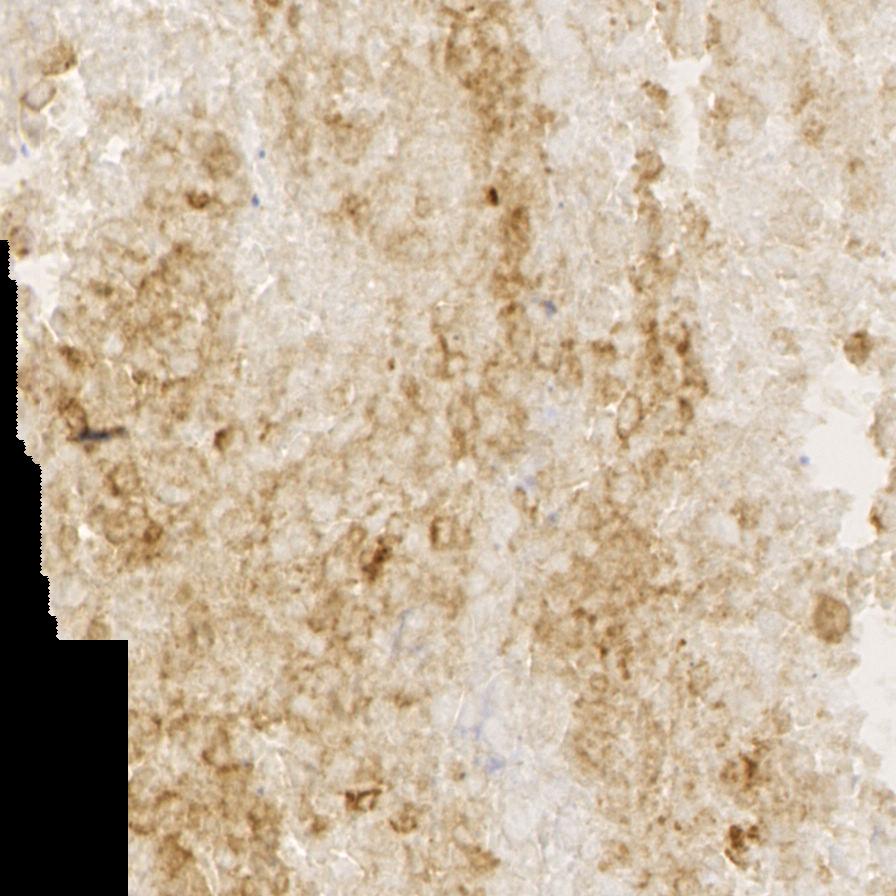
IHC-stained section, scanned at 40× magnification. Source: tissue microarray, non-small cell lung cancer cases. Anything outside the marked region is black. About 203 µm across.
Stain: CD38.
{"tissue": "necrosis"}